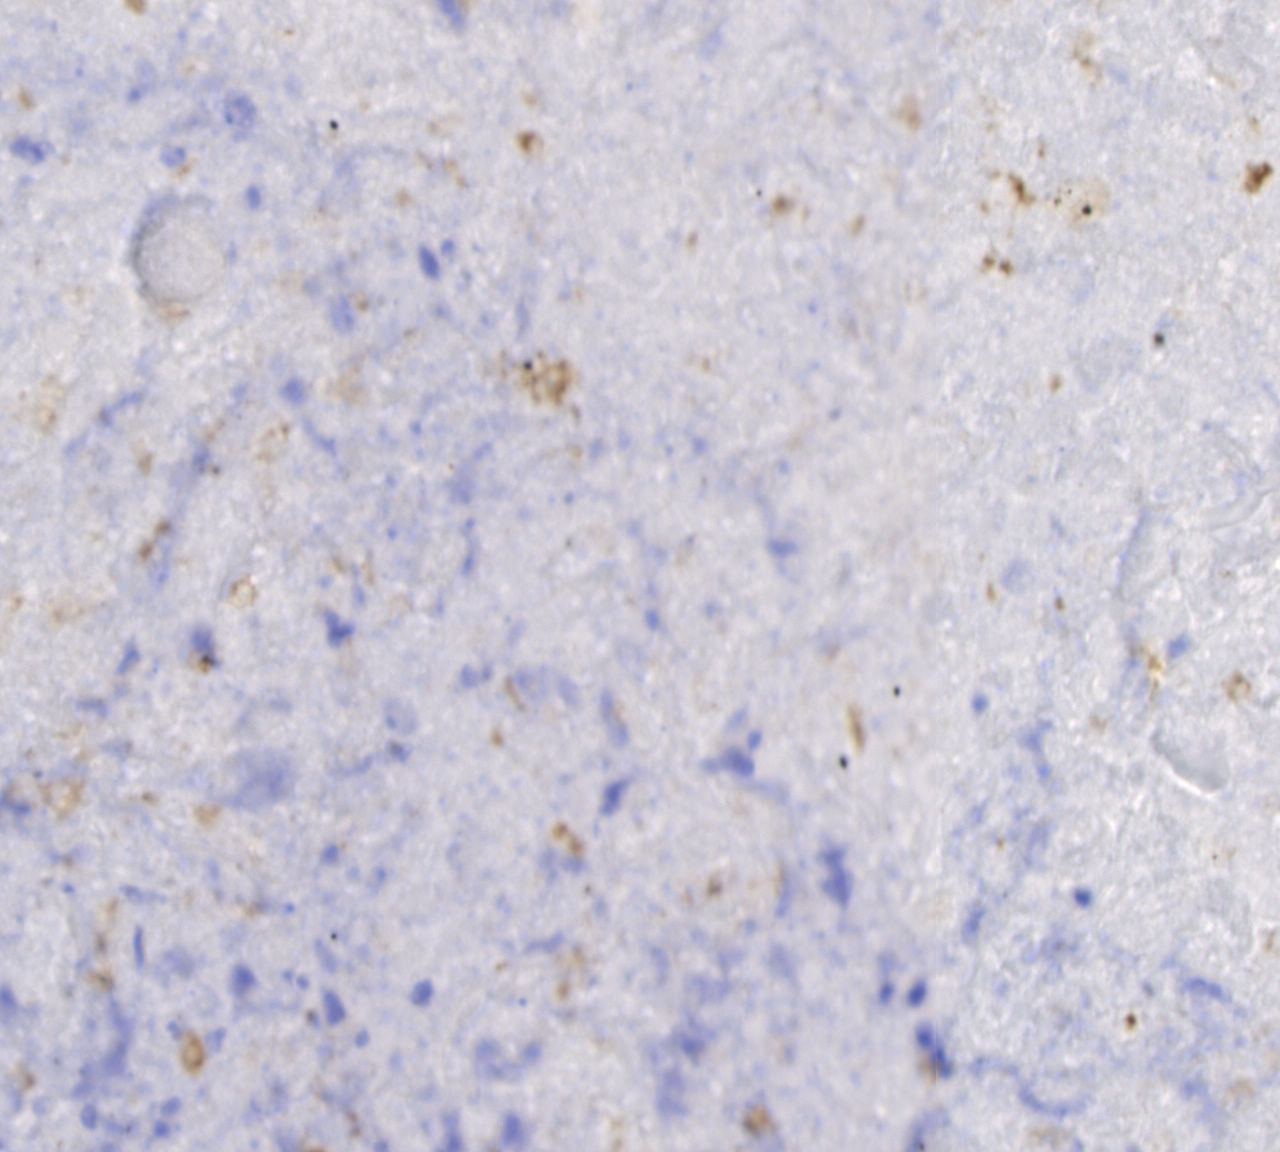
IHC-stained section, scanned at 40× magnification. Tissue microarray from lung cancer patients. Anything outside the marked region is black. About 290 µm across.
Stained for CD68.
Predominantly necrotic tissue.